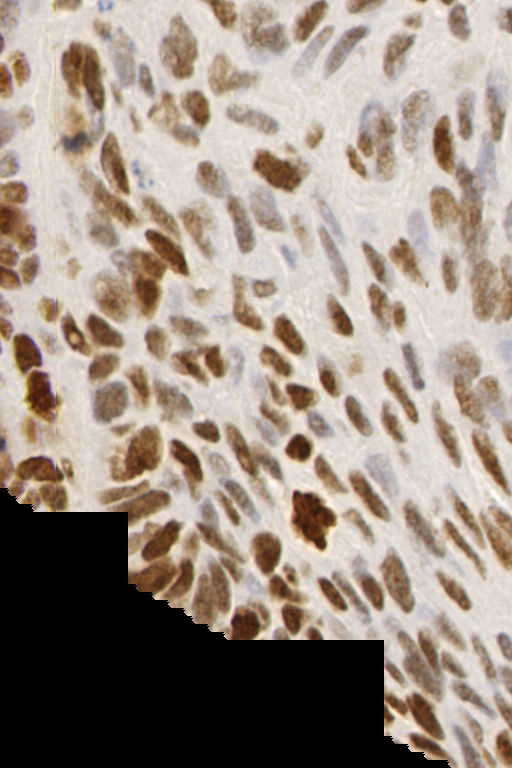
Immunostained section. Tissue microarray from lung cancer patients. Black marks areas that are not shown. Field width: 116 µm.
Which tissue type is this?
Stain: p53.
Tumor.